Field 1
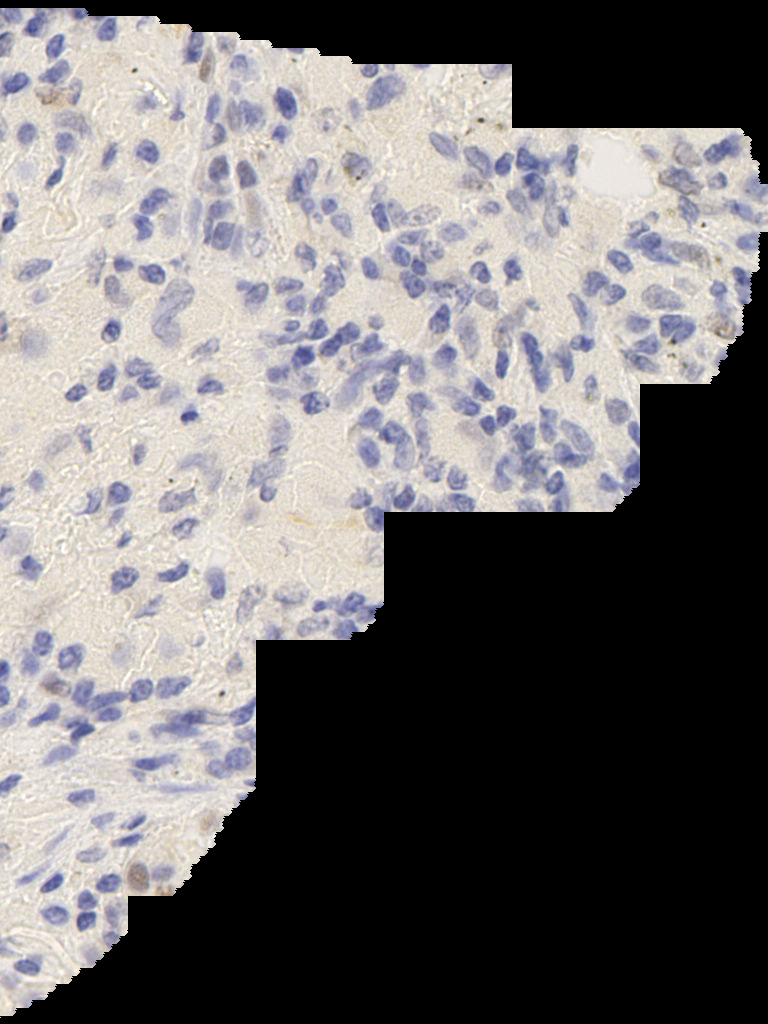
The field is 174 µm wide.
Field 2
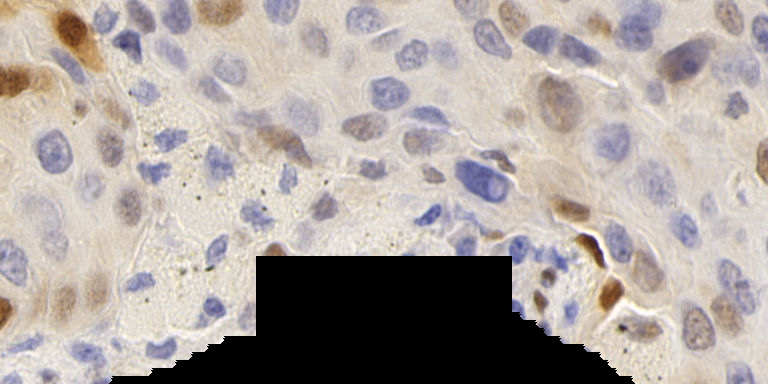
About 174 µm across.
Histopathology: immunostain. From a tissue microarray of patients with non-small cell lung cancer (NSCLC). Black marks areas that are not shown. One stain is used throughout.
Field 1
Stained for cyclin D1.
The field consists mainly of stromal tissue.
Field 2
The field consists mainly of tumor cells.